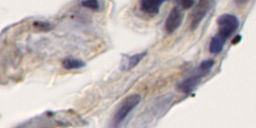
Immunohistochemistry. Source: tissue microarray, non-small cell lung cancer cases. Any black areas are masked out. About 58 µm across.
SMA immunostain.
{"tissue": "alveoli"}